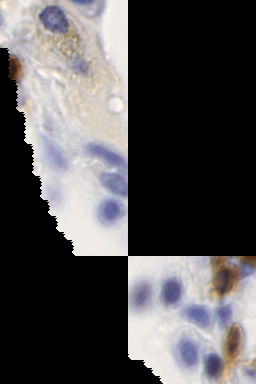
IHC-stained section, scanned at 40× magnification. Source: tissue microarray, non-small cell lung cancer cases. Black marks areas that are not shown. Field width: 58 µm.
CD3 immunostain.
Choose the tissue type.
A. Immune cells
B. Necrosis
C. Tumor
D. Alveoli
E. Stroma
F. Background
D. Alveoli